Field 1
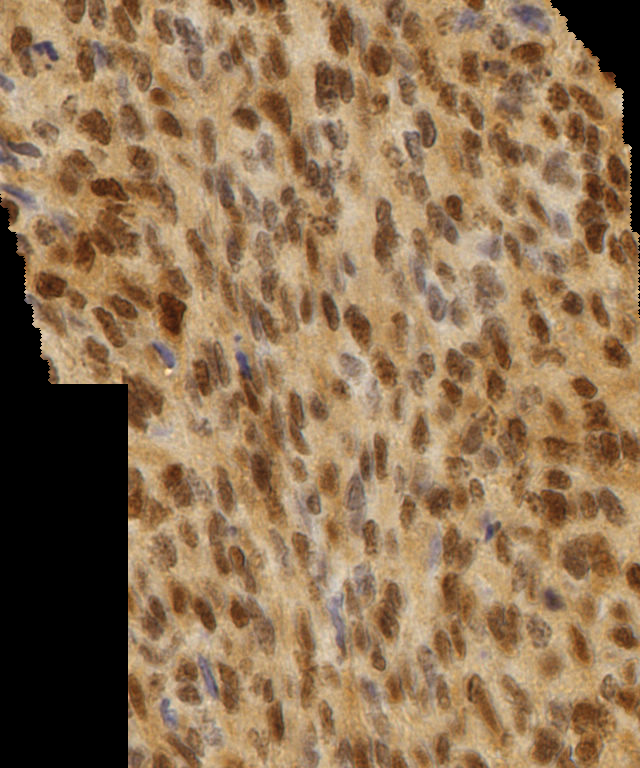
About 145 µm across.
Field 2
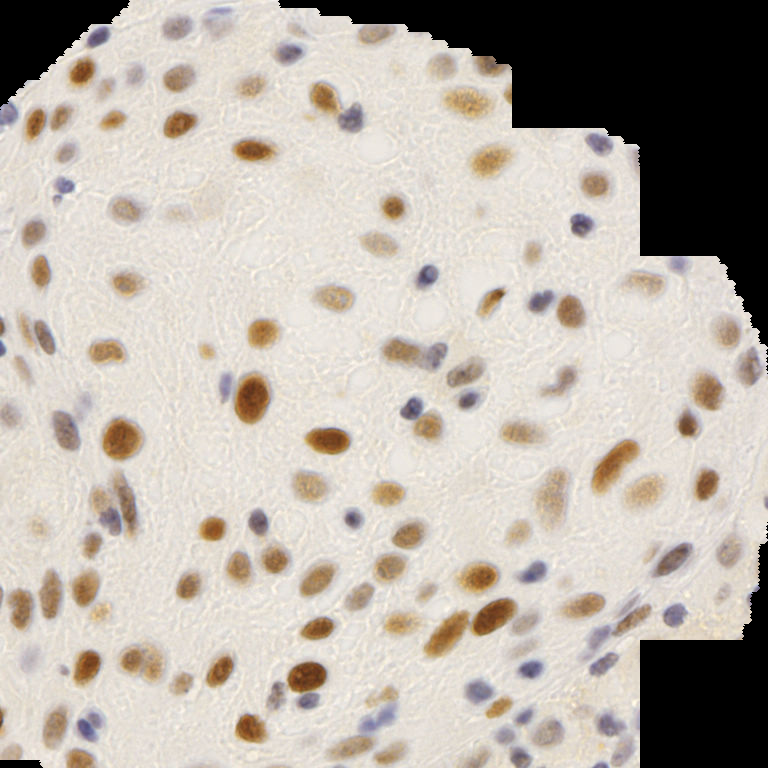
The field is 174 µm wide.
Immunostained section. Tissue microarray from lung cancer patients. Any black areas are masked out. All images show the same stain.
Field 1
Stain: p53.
{"tissue": "tumor"}
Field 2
{"tissue": "tumor"}